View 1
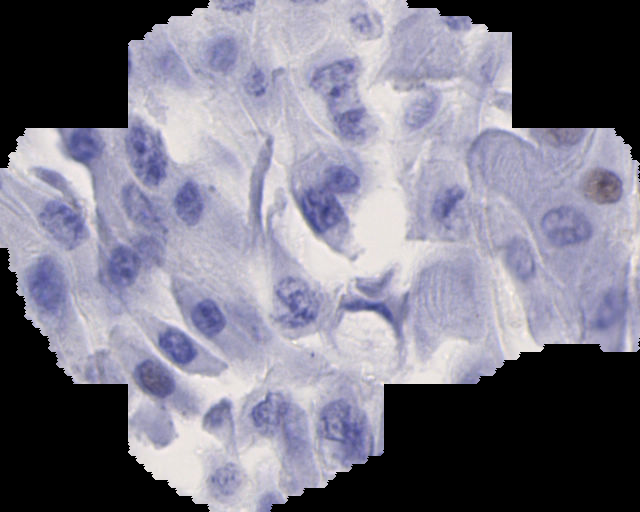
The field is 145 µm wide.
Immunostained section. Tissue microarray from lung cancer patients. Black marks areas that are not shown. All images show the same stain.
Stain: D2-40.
The field consists mainly of tumor tissue.
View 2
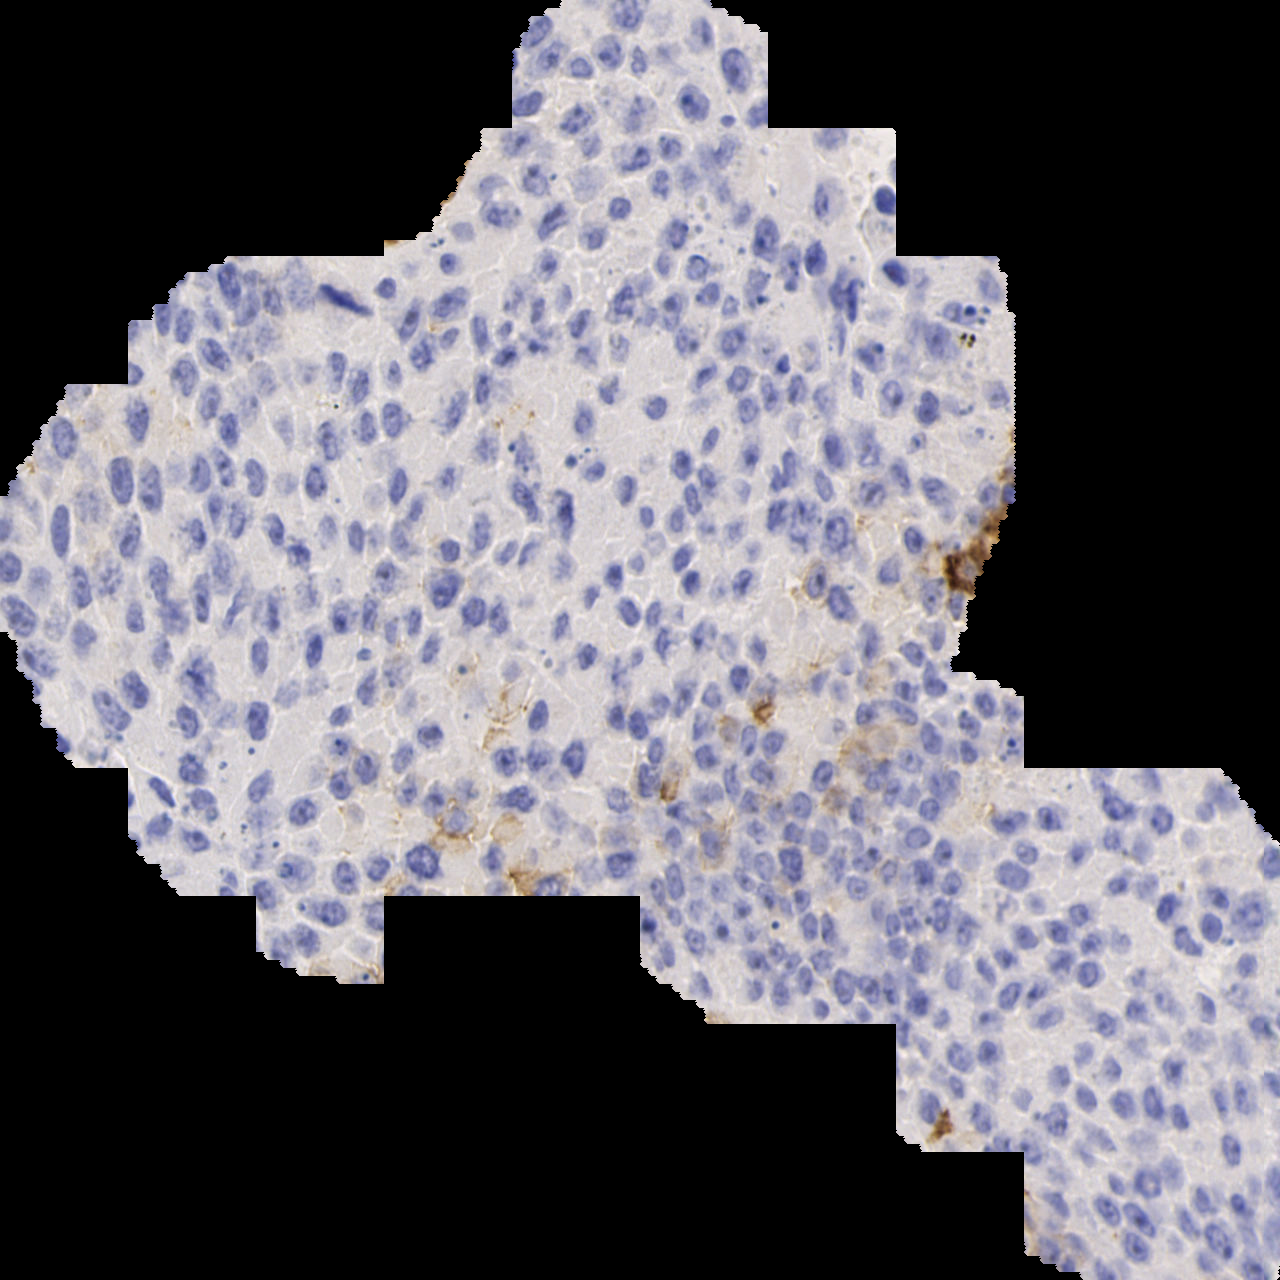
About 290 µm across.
The field consists mainly of tumor tissue.